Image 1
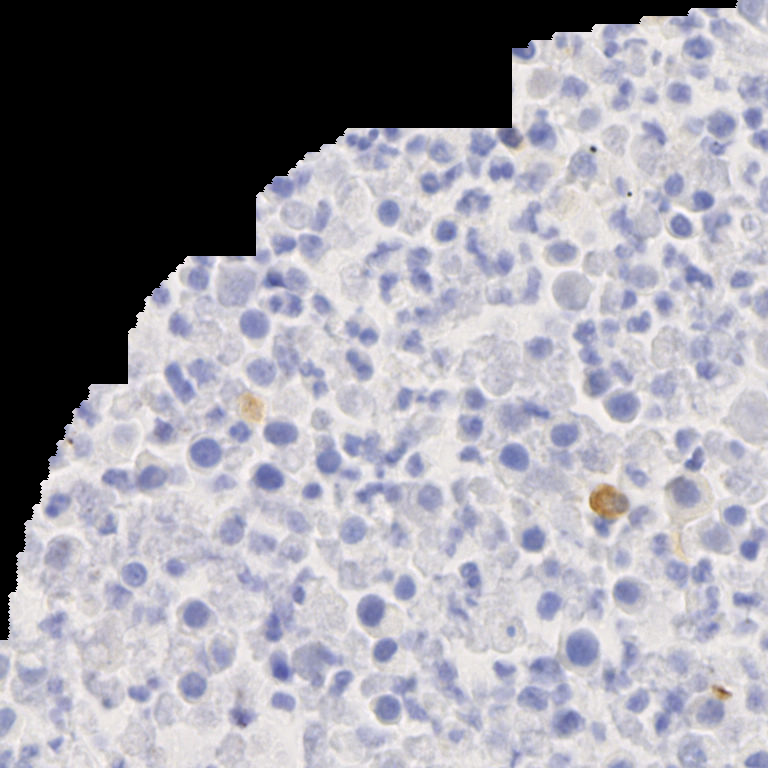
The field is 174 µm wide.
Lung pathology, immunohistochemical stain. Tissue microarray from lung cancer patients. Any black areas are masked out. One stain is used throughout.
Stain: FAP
Tissue: tumor
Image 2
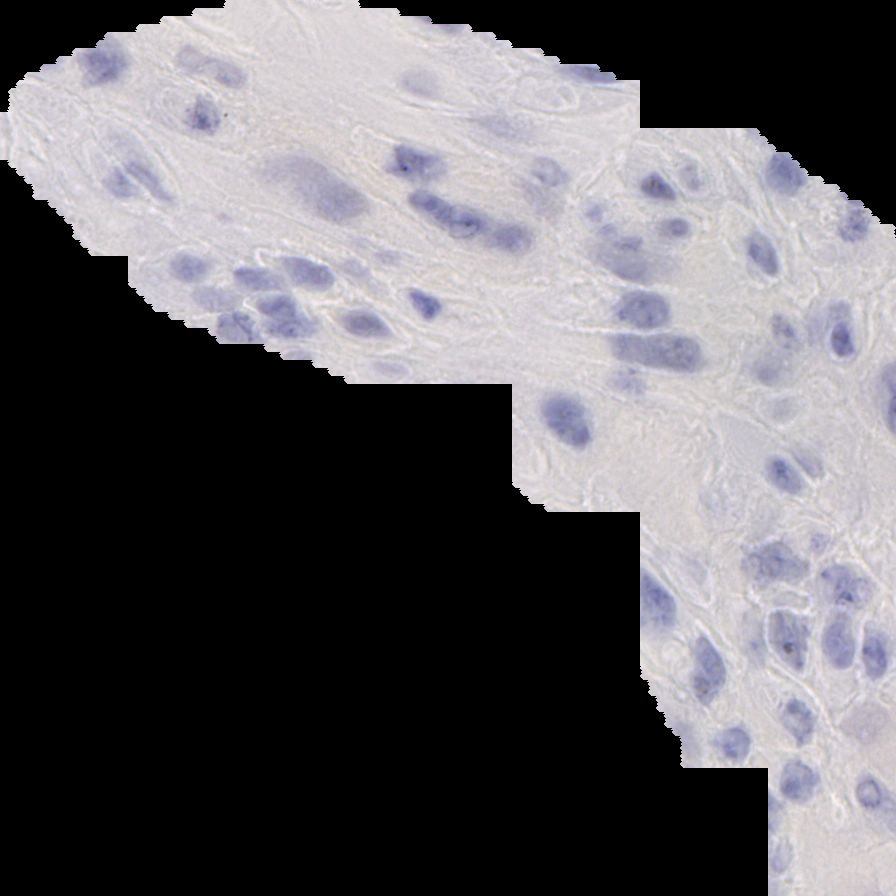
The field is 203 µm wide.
Tissue: tumor
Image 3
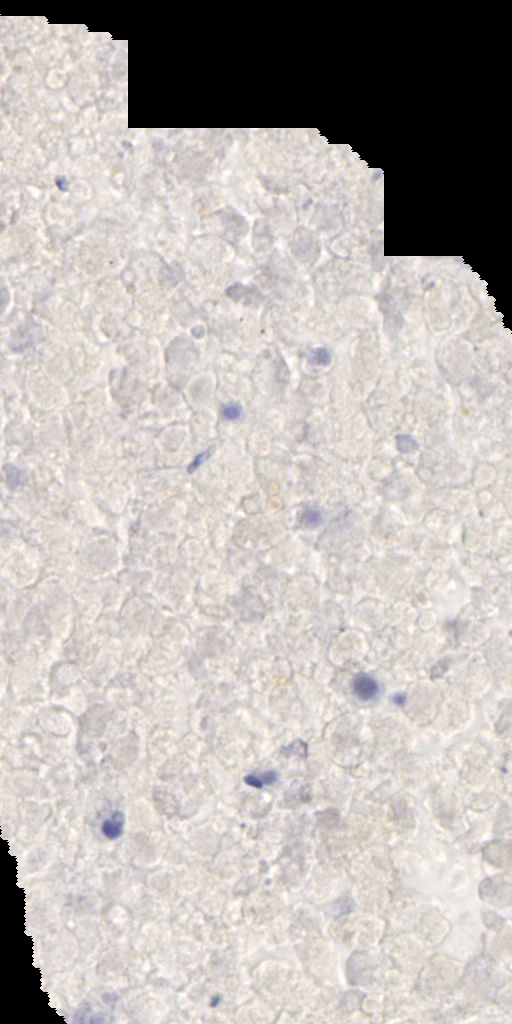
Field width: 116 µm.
Tissue: necrosis